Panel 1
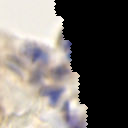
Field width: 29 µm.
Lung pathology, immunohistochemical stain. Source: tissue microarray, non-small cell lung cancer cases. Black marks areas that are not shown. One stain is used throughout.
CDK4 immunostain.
This field shows alveoli.
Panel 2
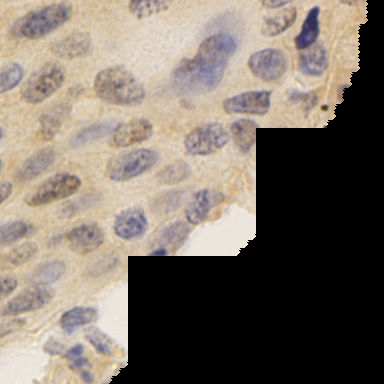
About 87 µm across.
Tissue type: tumor cells.